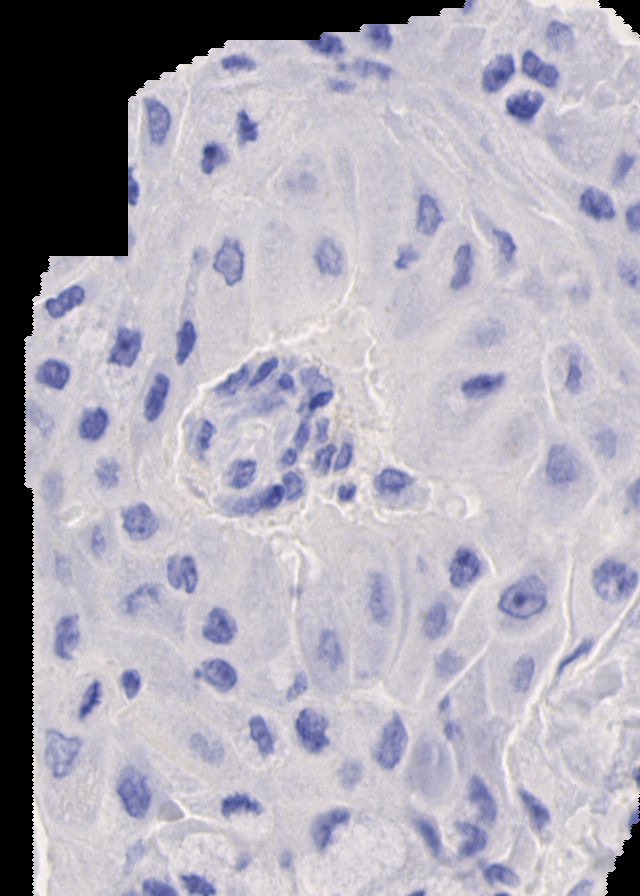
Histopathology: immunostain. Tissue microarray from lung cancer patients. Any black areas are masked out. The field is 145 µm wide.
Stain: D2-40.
The field consists mainly of tumor.